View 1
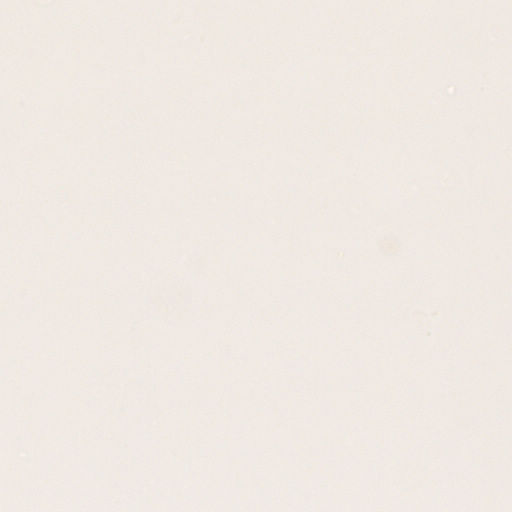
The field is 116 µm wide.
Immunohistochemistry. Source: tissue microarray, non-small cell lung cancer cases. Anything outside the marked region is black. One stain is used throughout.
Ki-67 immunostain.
Background.
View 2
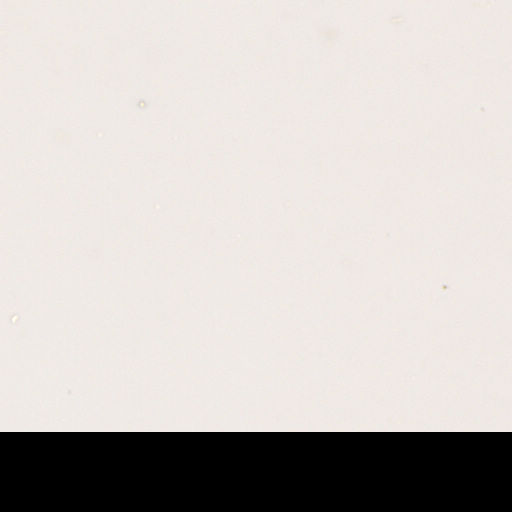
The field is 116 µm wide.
Labeled "background".